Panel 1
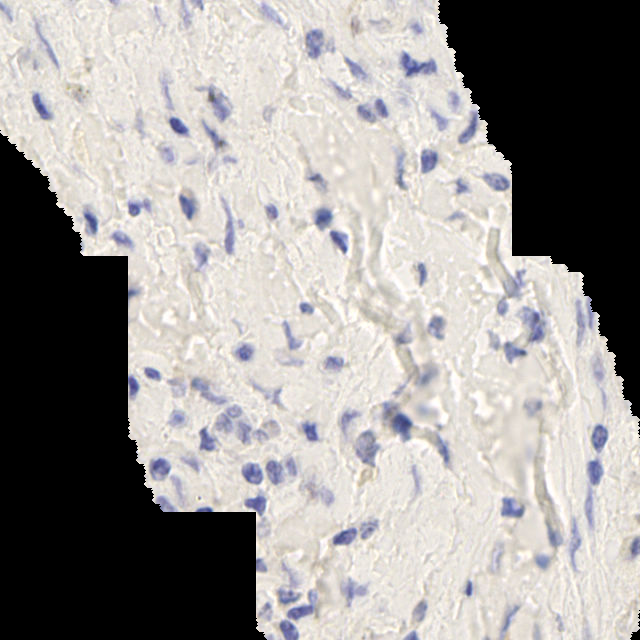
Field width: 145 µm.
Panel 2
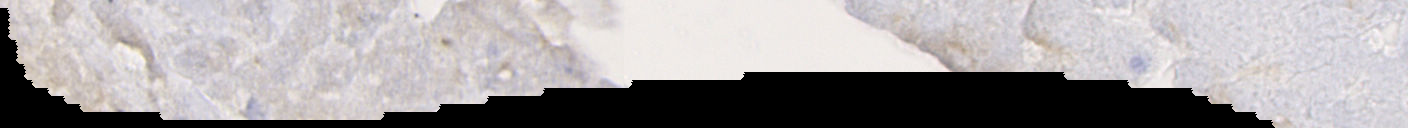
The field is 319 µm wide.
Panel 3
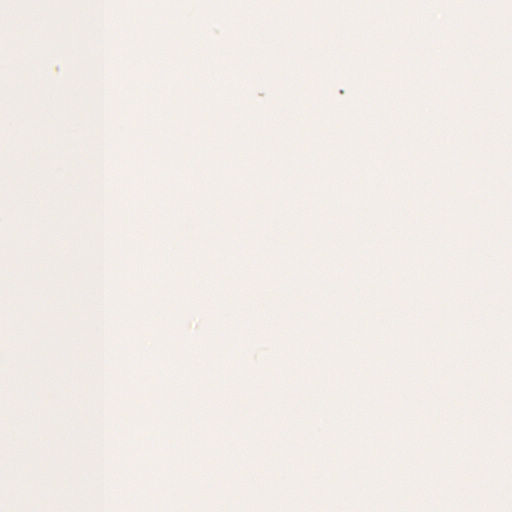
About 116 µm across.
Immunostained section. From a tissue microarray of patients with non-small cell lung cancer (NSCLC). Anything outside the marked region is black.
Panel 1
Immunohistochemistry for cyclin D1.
Stroma.
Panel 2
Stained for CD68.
Predominantly necrotic tissue.
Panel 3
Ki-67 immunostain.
Background.